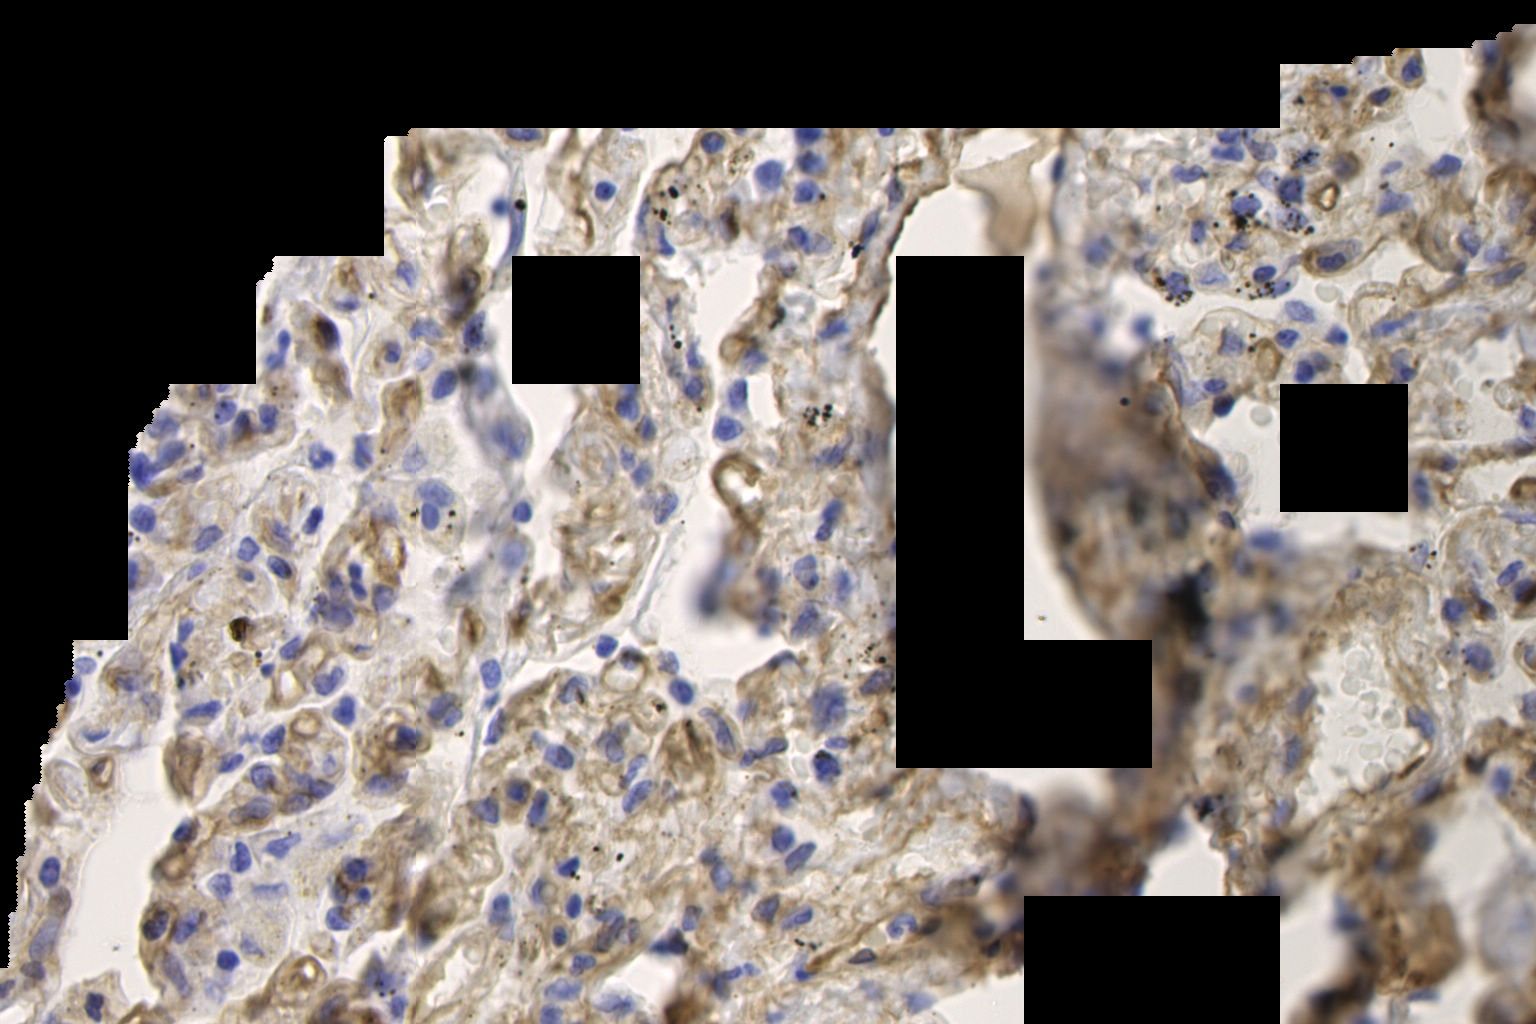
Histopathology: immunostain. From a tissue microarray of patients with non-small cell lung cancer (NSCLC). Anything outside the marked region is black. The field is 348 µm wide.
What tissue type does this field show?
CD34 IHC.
Alveolar tissue.